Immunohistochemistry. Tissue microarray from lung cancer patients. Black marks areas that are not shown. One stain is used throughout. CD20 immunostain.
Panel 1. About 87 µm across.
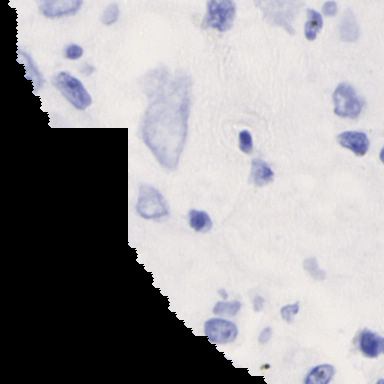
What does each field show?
Tumor.
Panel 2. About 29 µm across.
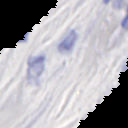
Stroma.
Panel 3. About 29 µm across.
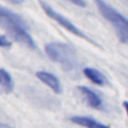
Stroma.
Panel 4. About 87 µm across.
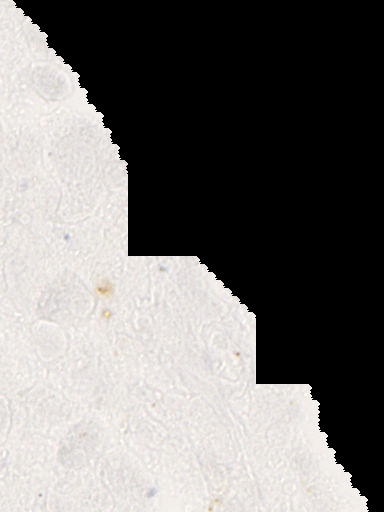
Necrotic tissue.